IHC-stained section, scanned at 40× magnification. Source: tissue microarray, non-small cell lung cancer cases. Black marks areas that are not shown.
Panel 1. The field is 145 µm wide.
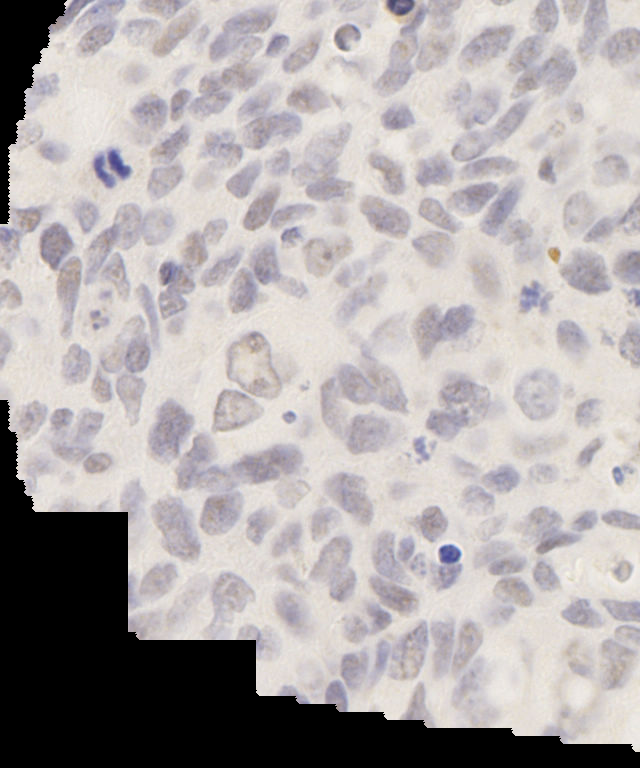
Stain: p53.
Tissue type: tumor cells.
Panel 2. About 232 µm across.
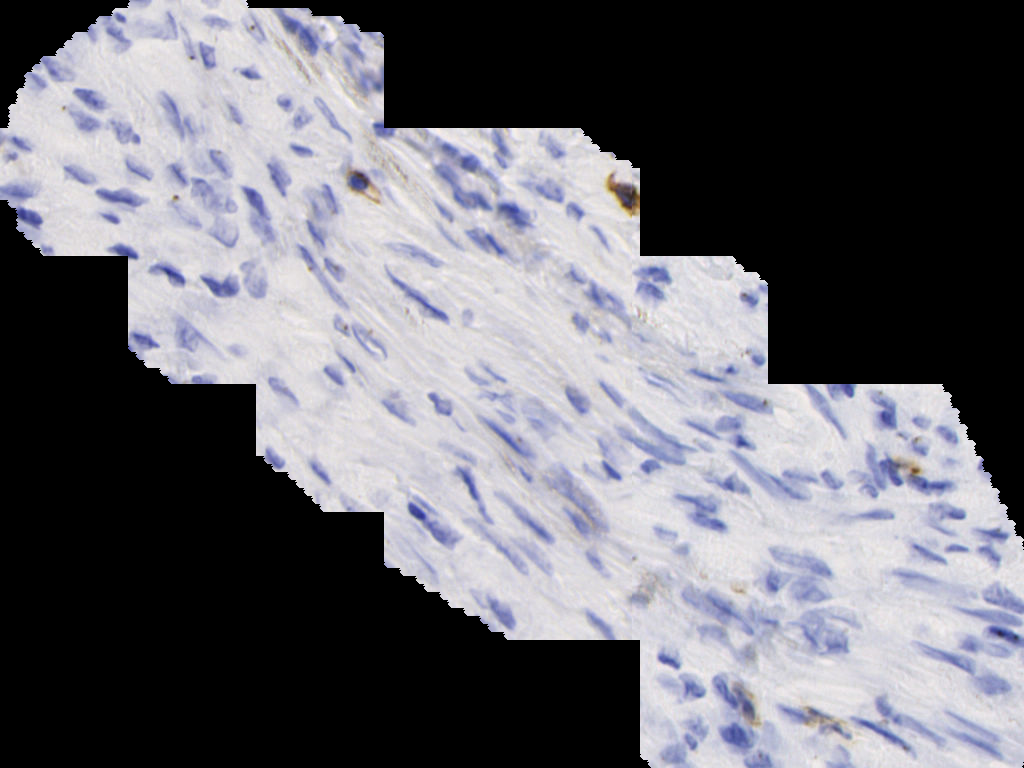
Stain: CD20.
The region was marked as stromal tissue.
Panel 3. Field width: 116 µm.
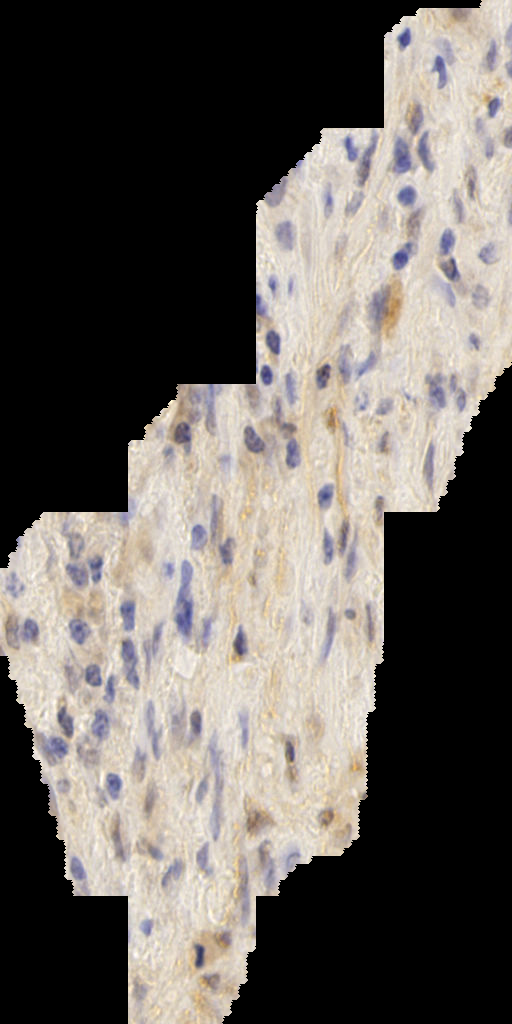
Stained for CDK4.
The region was marked as stromal tissue.
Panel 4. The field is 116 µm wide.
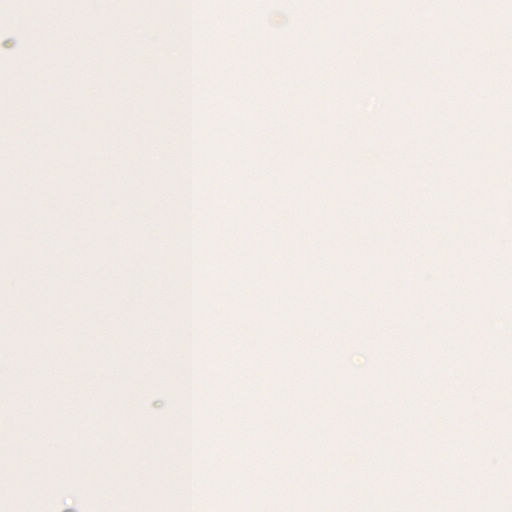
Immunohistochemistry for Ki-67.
Tissue type: background.